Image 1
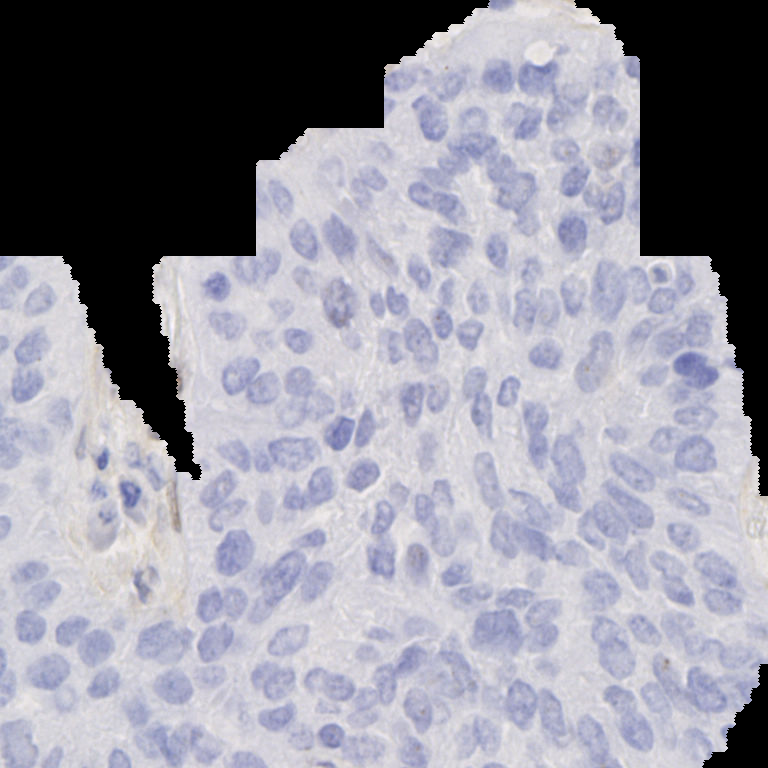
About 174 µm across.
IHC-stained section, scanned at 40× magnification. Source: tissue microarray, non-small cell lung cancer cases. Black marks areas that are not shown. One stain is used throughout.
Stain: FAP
Tissue: tumor
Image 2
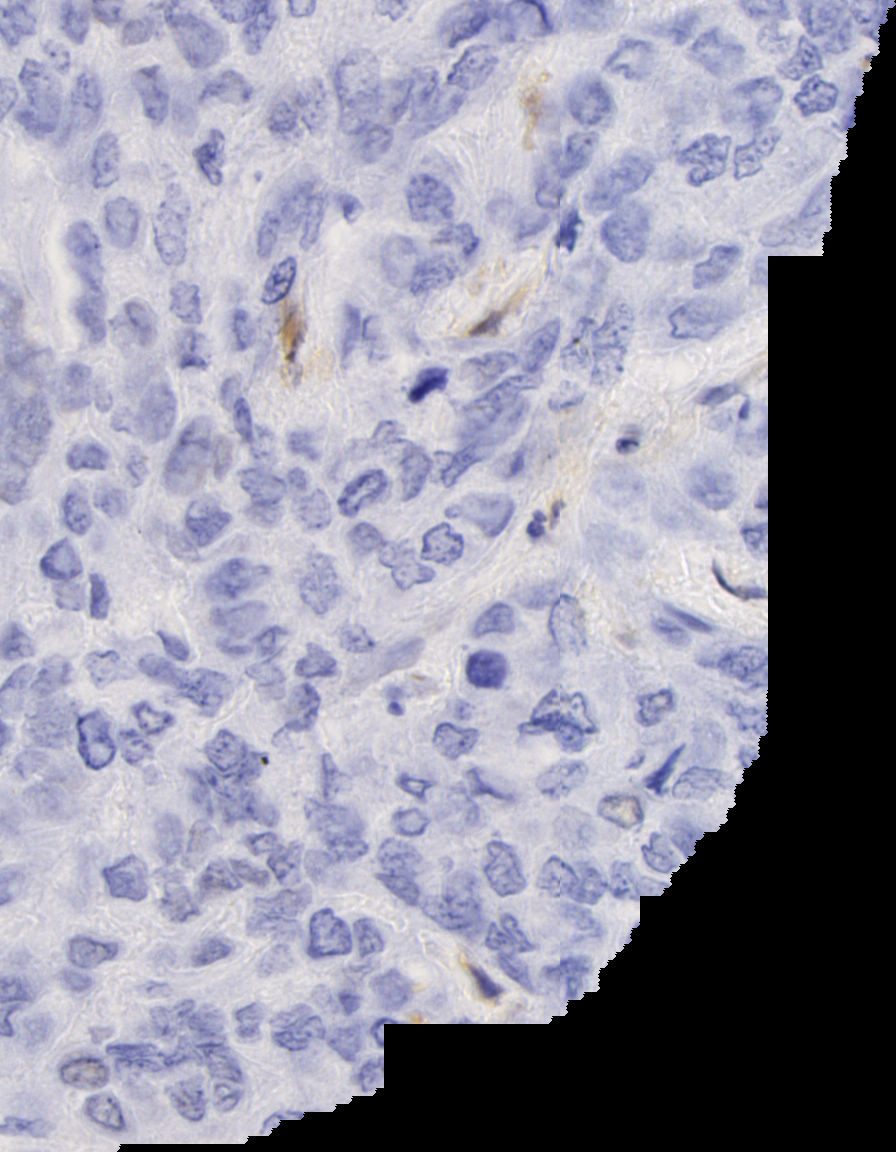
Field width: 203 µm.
Tissue: tumor
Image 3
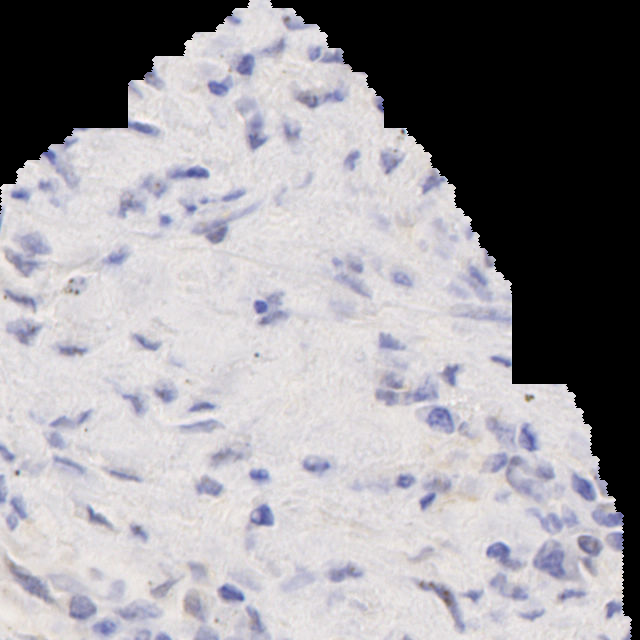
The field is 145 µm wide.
Tissue: stroma
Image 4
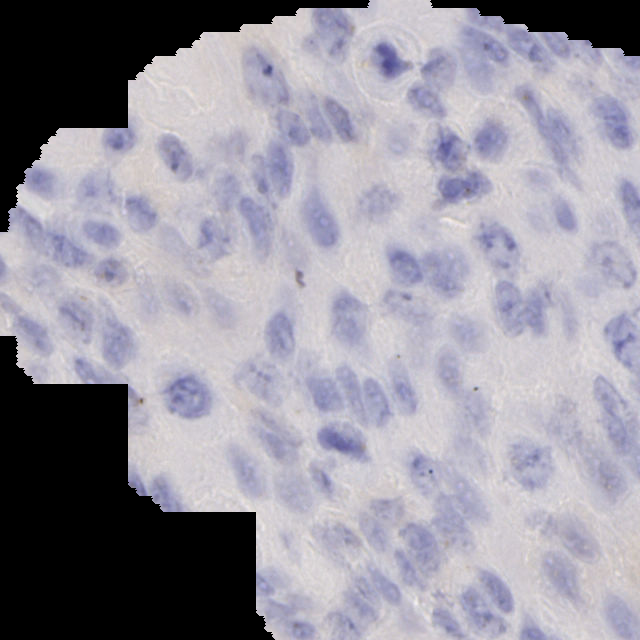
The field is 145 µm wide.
Tissue: stroma